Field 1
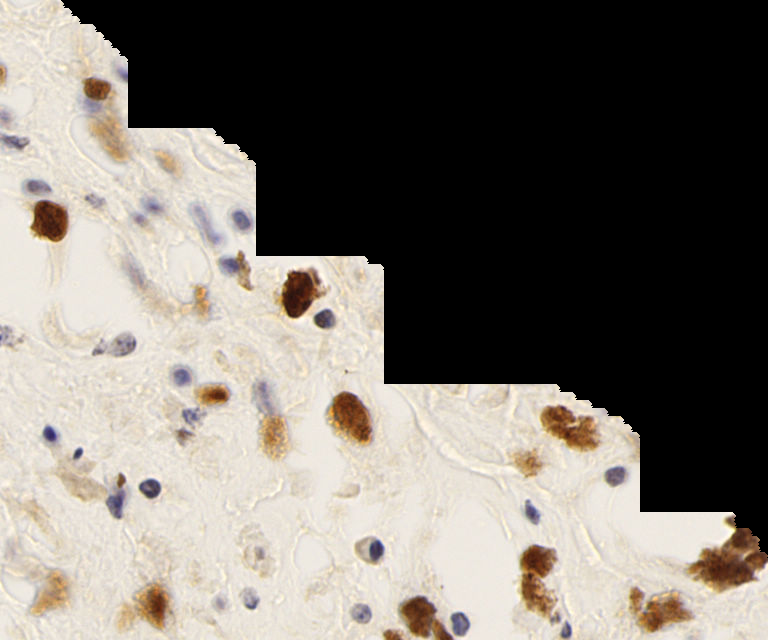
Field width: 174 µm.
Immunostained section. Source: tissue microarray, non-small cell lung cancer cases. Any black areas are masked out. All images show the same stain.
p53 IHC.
The region was marked as stromal tissue.
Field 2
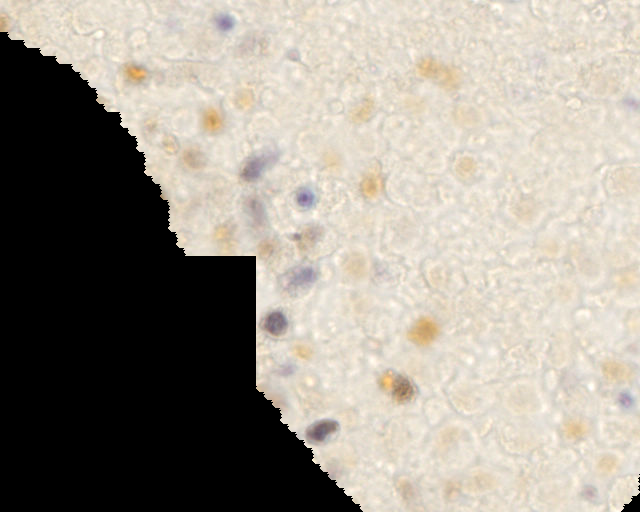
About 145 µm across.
Necrosis.
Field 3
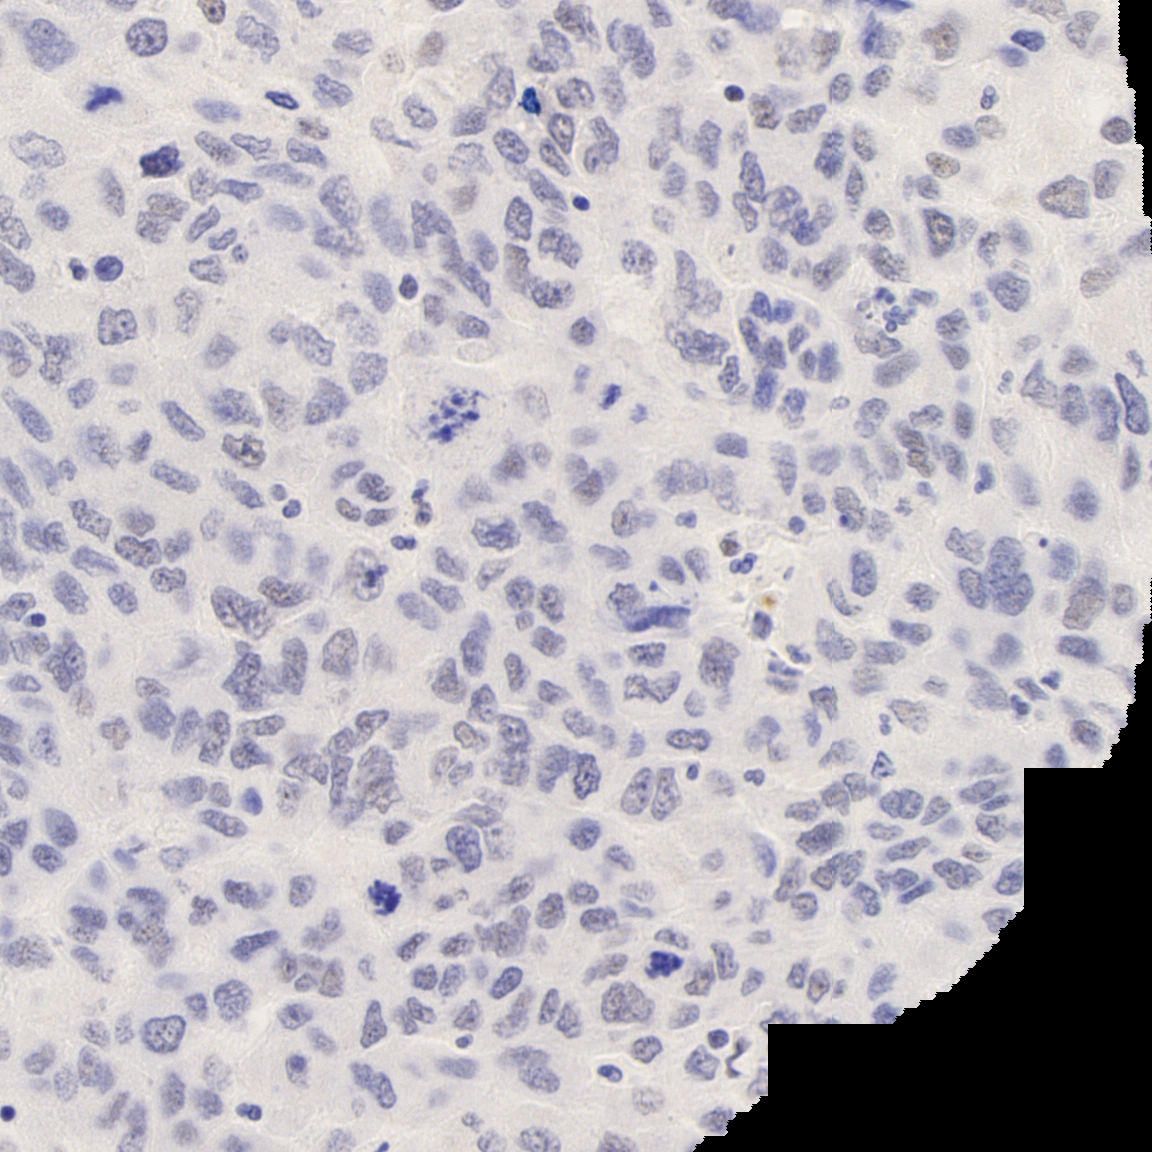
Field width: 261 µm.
Tissue type: tumor.